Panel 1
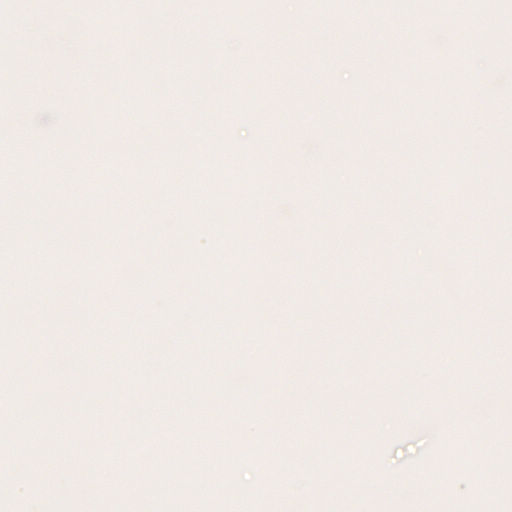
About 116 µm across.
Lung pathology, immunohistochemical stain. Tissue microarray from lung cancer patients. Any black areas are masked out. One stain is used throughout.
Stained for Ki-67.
Tissue type: background.
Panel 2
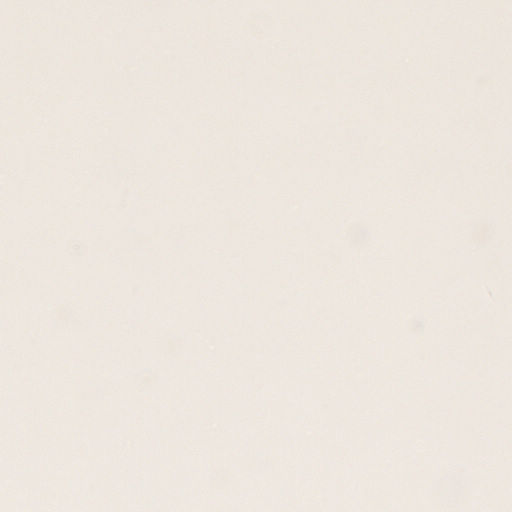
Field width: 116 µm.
Tissue type: background.
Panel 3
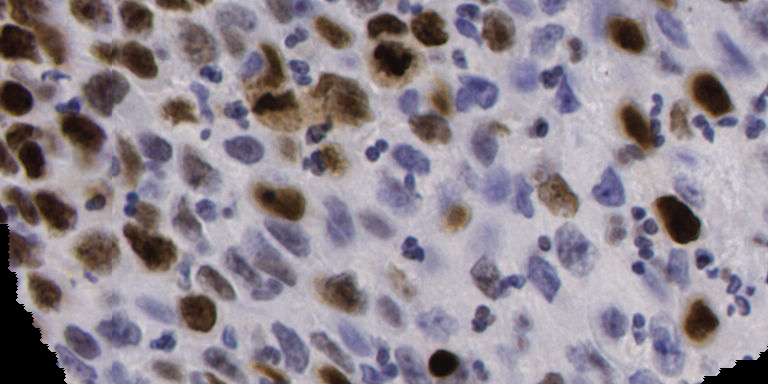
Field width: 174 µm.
Tumor tissue.